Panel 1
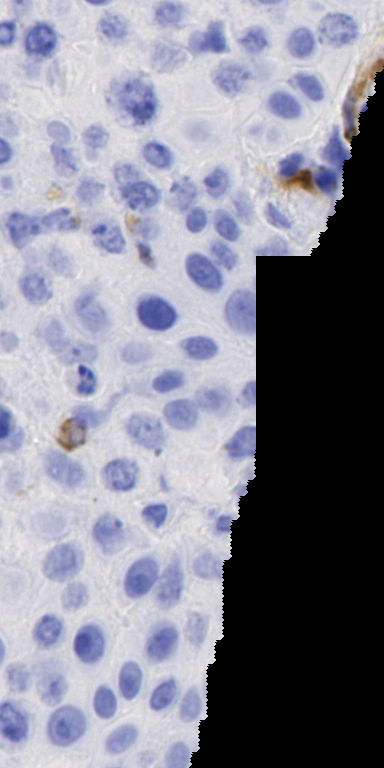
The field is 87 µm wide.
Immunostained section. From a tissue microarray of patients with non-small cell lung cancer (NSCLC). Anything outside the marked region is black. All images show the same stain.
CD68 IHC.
Tissue type: tumor.
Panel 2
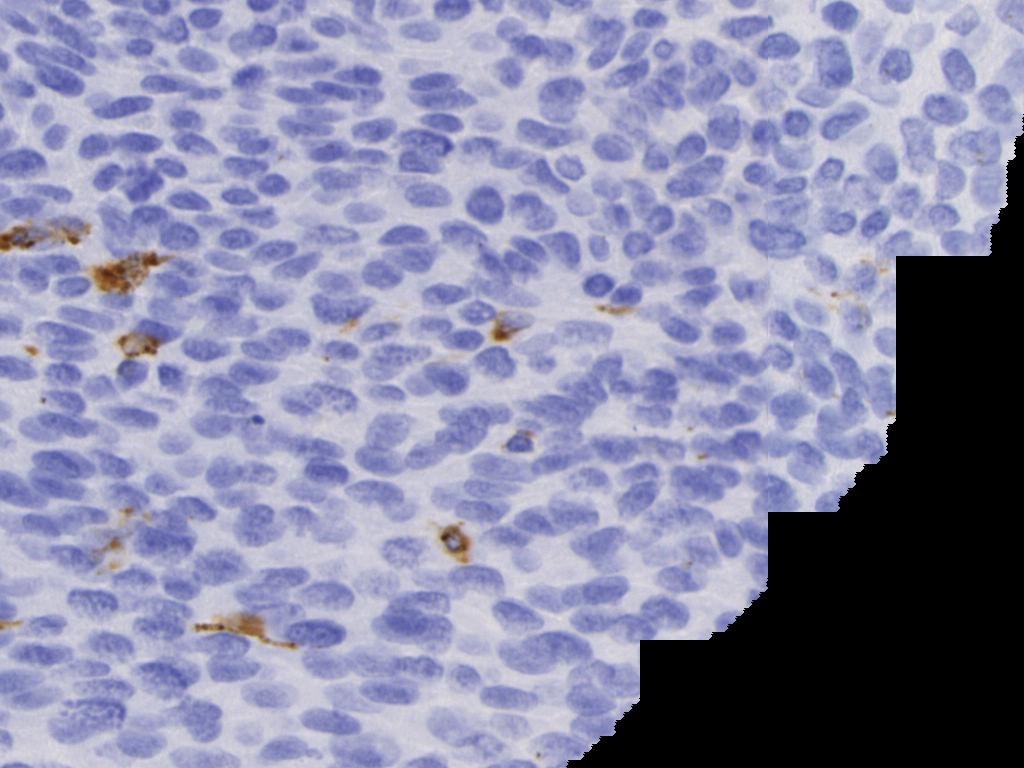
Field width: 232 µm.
The region was marked as tumor.
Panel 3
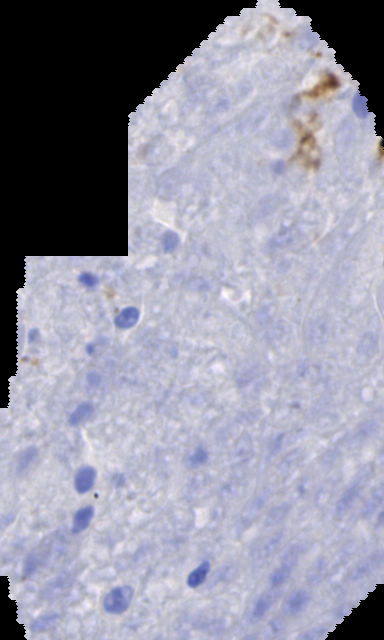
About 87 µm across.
The field consists mainly of necrotic tissue.
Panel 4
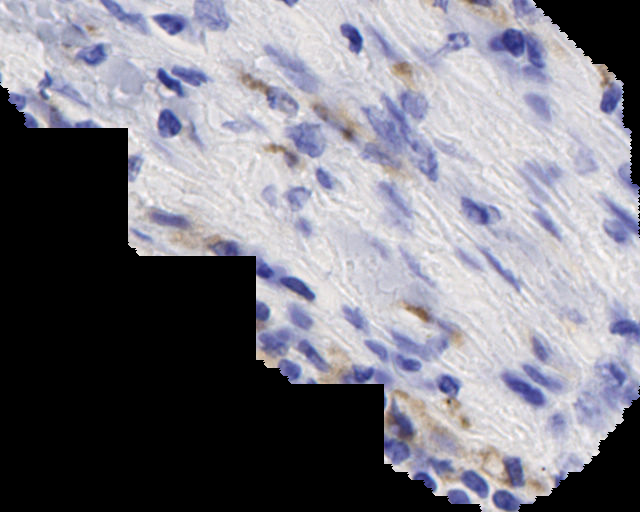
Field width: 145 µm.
Predominantly stroma.
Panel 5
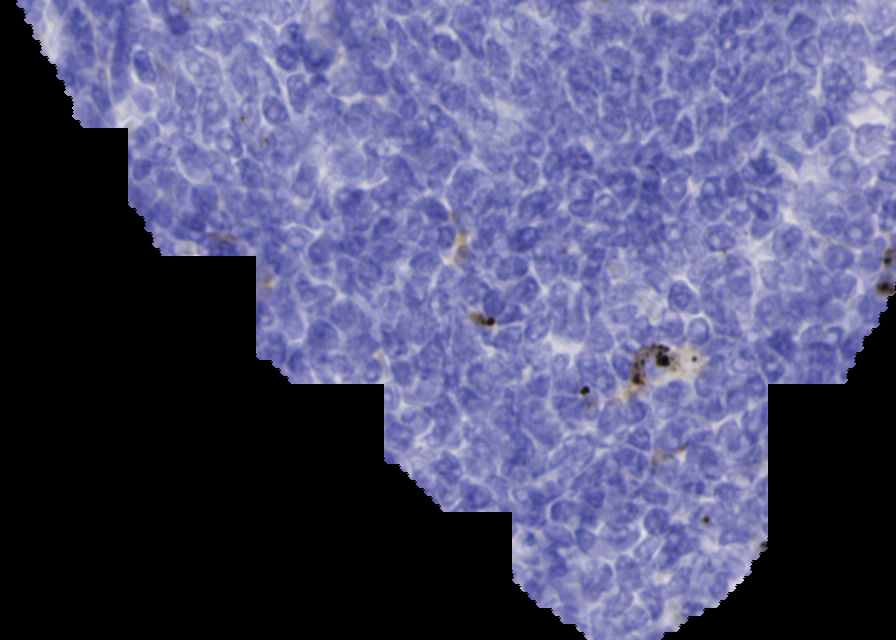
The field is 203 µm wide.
The field consists mainly of immune cells.
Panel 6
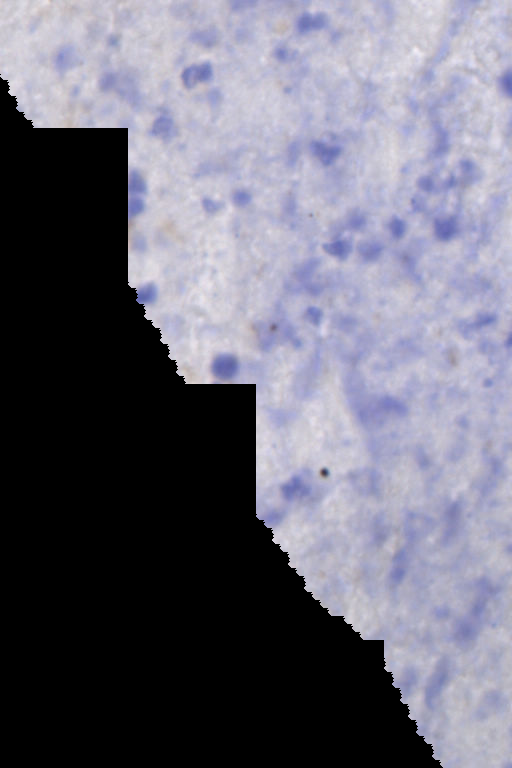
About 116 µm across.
Tissue type: necrotic tissue.